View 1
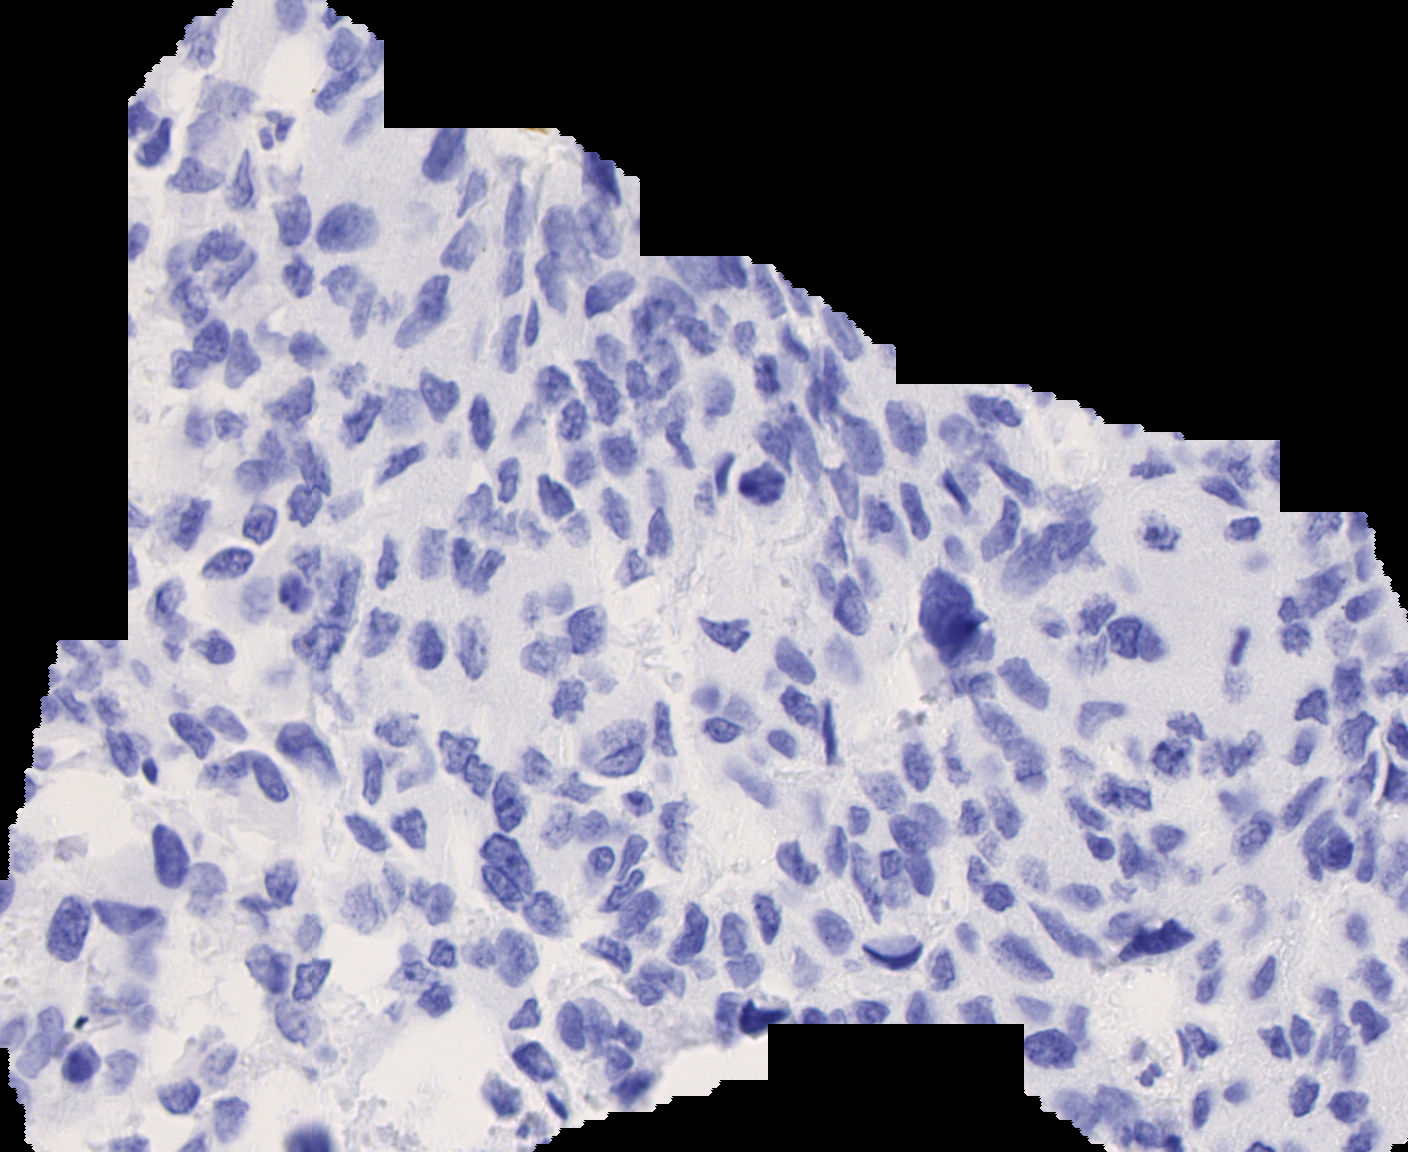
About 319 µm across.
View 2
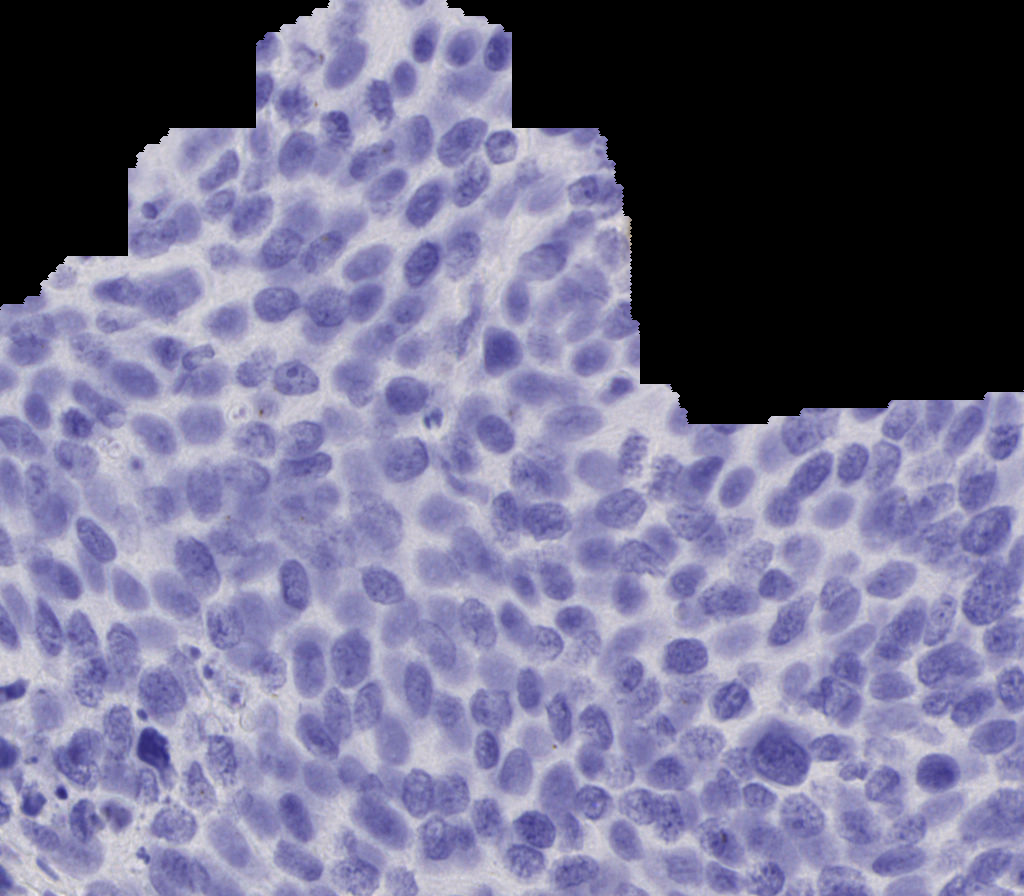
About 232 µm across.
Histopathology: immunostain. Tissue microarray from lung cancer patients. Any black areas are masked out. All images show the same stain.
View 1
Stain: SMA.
Predominantly tumor.
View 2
Tissue type: tumor.